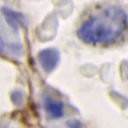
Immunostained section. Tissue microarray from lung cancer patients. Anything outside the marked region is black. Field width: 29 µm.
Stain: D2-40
Tissue: alveoli